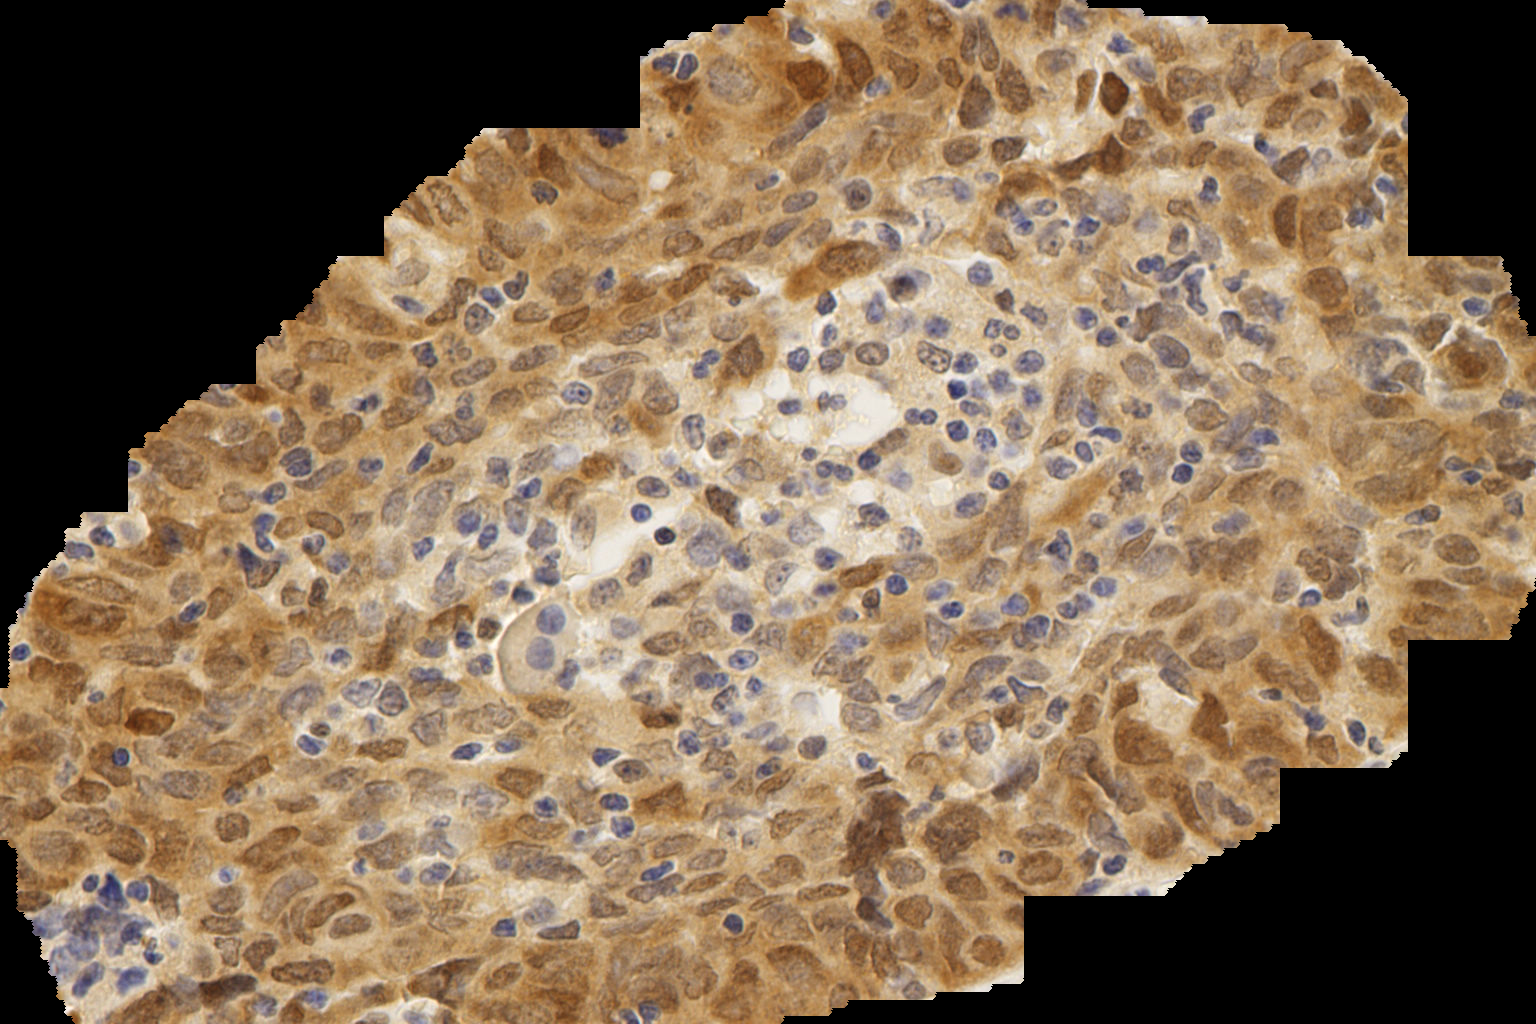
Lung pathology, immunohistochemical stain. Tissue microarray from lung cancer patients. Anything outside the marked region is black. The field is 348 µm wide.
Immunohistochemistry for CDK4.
Predominantly tumor.